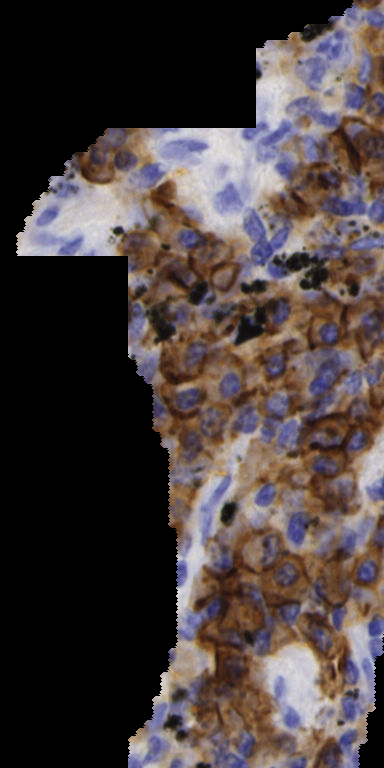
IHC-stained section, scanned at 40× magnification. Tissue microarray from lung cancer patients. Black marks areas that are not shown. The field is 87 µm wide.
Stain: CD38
Tissue: immune cells